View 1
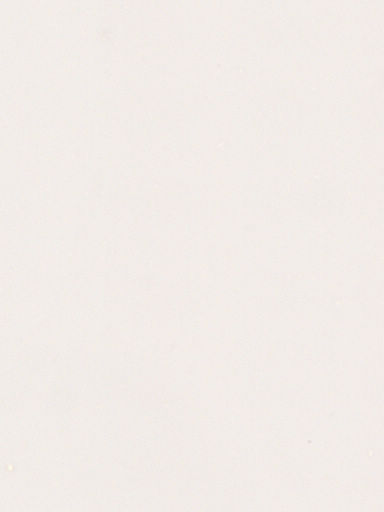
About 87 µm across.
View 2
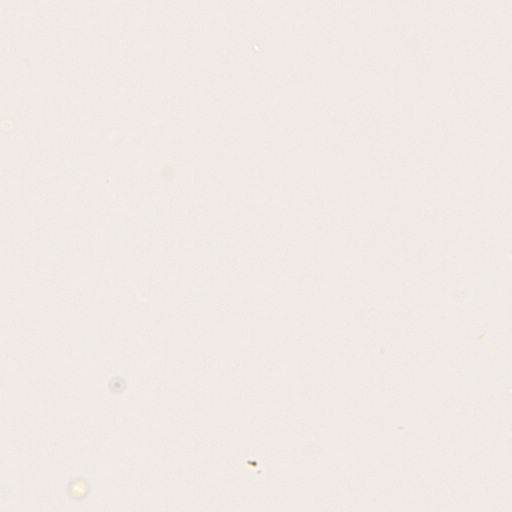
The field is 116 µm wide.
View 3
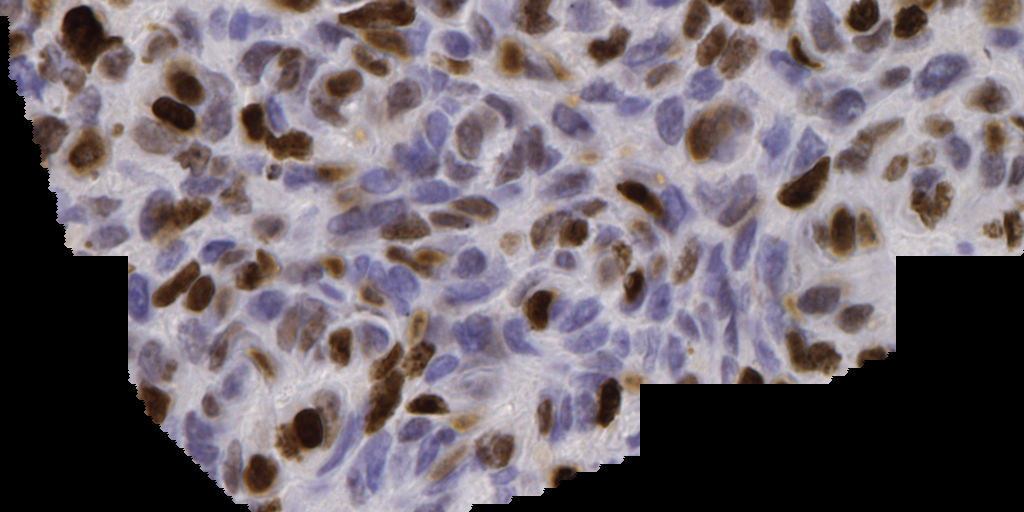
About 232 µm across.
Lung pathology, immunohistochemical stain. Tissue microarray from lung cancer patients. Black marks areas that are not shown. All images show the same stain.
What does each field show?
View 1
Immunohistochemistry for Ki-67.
Background.
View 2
Background.
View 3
Tumor tissue.